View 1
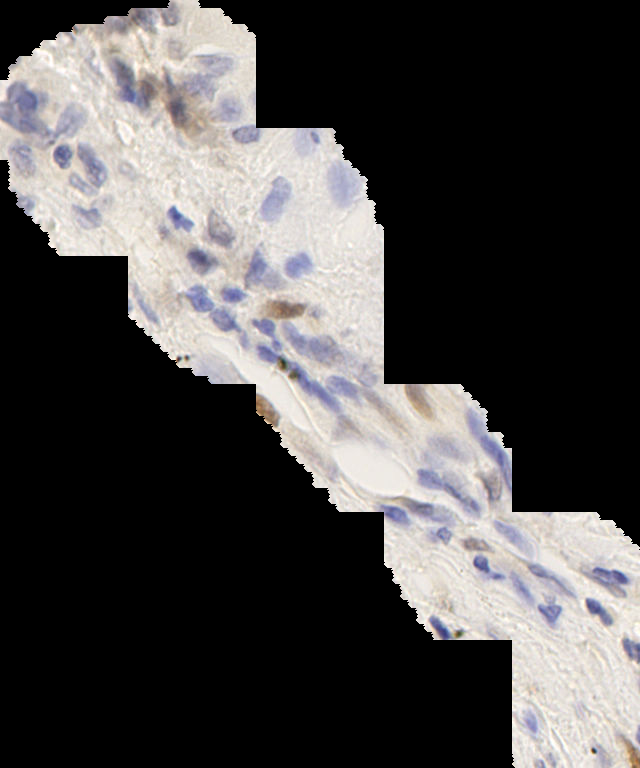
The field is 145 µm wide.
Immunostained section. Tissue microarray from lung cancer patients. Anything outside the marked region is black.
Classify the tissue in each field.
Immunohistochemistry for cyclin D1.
Stroma.
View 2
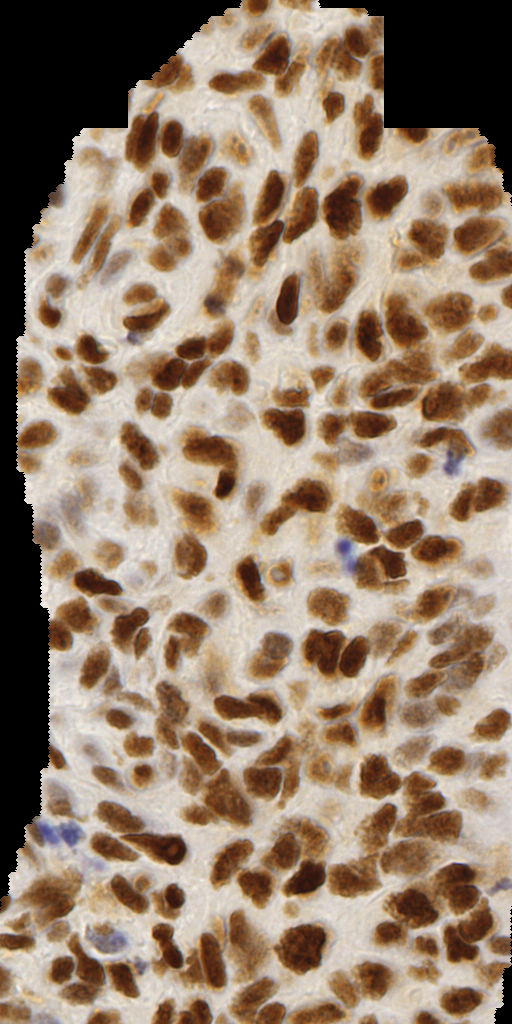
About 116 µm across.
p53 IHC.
Tumor cells.